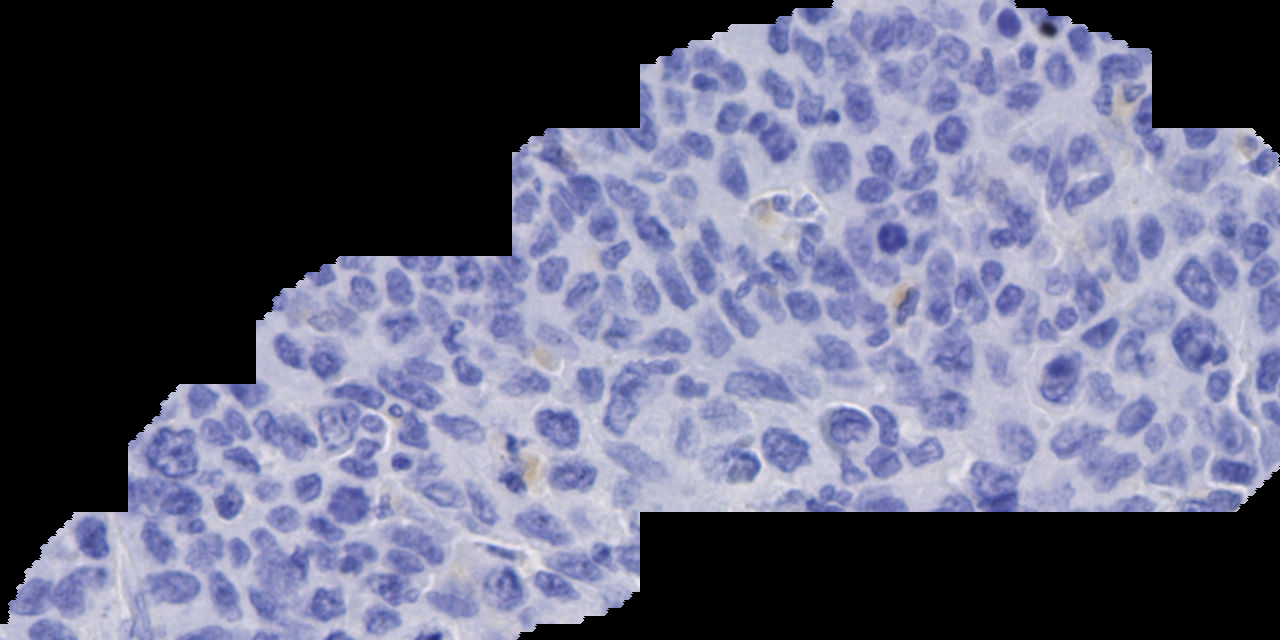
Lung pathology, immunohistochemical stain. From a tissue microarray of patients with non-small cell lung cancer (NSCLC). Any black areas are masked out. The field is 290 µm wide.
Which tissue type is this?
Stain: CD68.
Tumor tissue.